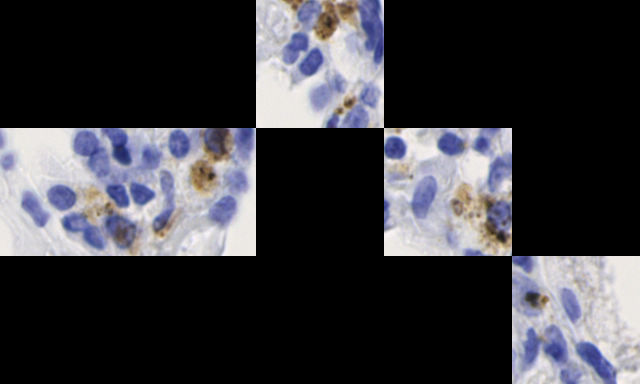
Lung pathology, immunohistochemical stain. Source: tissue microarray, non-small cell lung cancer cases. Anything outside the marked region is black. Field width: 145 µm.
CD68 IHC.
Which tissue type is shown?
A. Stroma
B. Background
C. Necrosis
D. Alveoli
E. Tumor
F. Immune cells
D. Alveoli